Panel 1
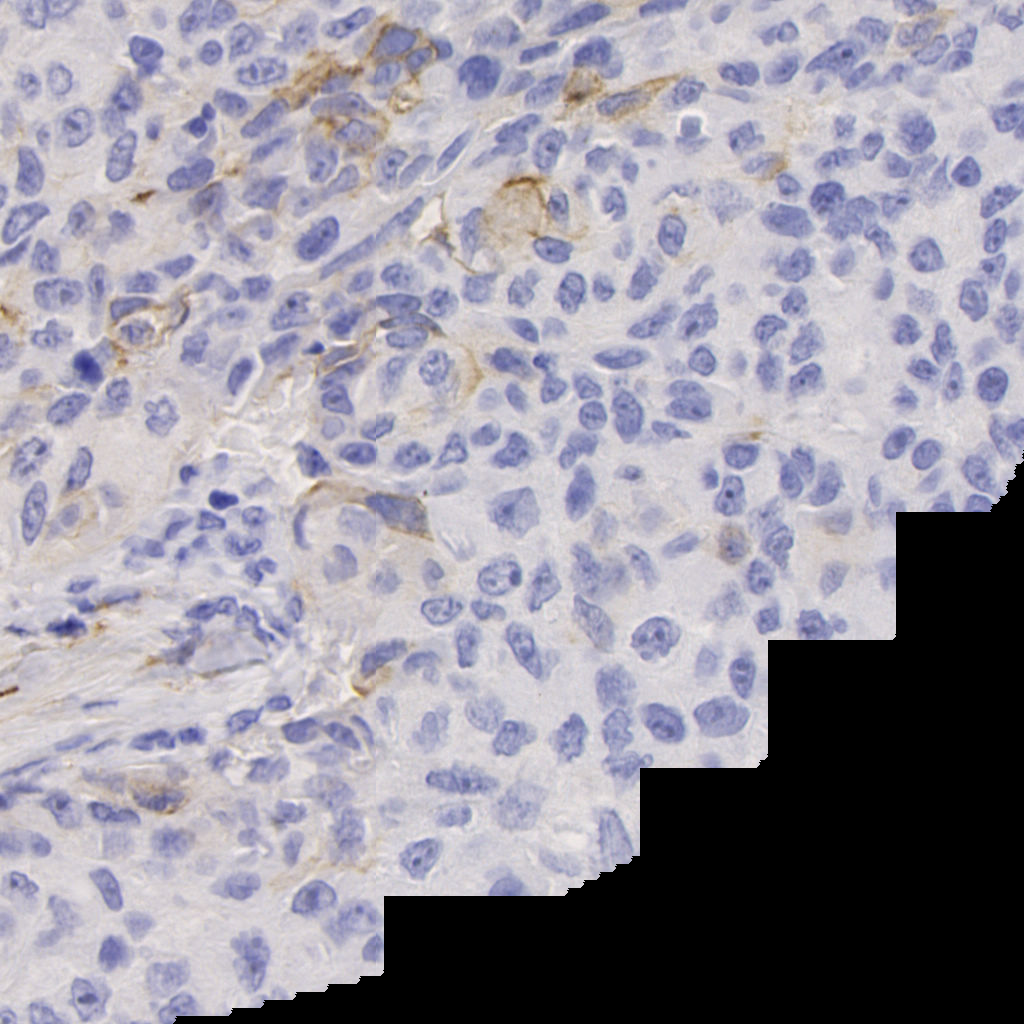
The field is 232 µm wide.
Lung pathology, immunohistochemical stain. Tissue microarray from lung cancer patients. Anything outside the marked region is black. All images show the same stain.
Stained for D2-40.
The region was marked as tumor tissue.
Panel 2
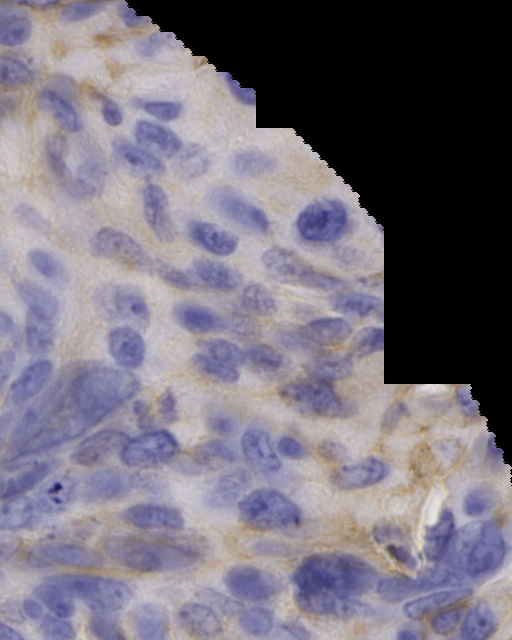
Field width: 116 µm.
The field consists mainly of tumor tissue.
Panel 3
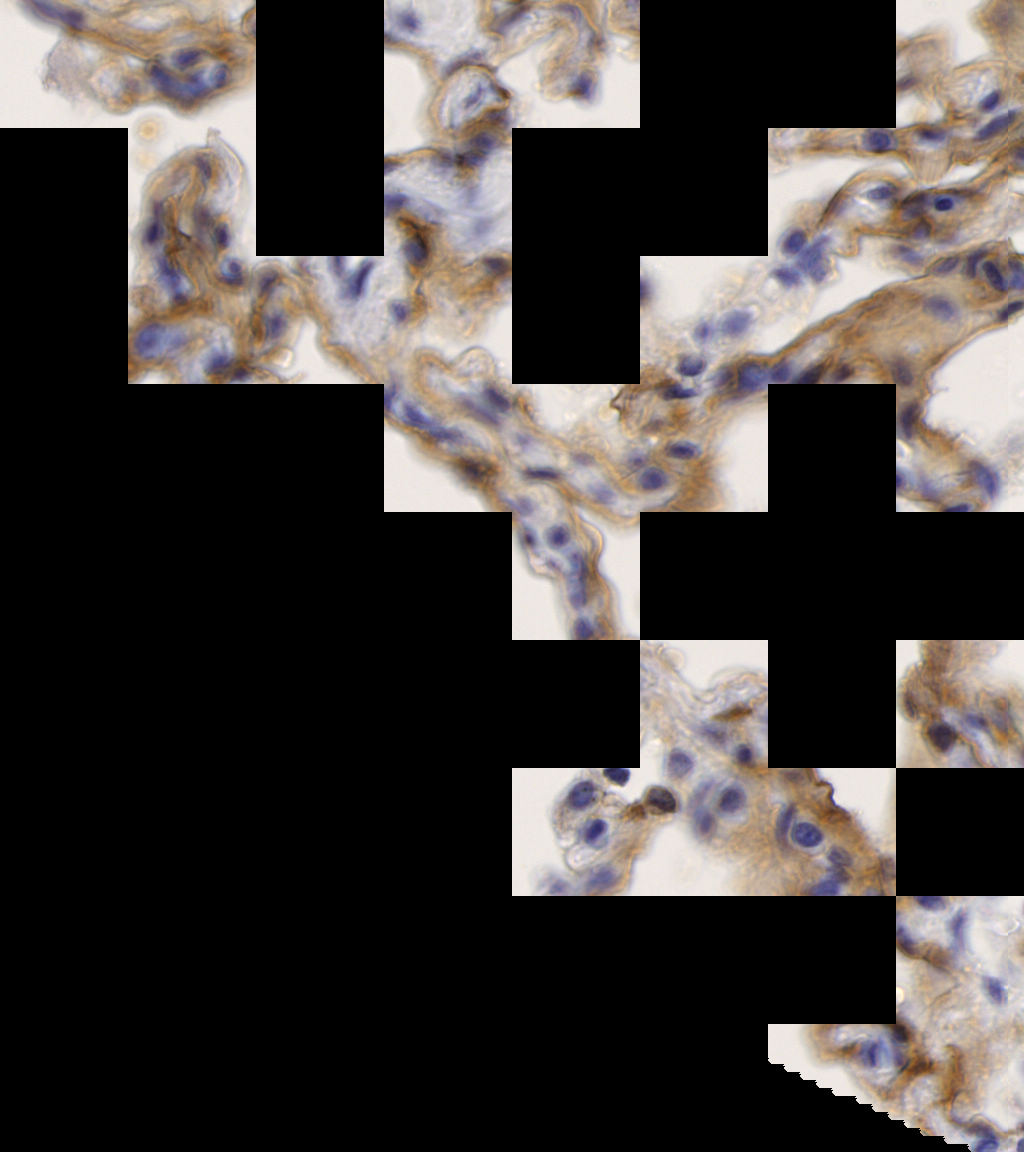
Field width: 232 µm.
This field shows alveoli.